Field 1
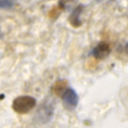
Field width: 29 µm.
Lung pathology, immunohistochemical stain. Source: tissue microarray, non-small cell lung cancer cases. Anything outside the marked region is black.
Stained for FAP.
The region was marked as alveoli.
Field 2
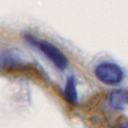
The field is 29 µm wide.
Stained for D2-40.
Predominantly alveoli.
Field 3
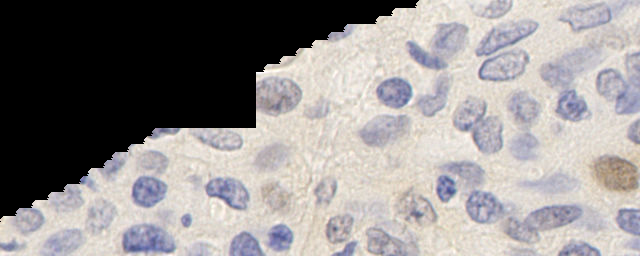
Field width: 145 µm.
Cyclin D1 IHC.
Predominantly tumor.
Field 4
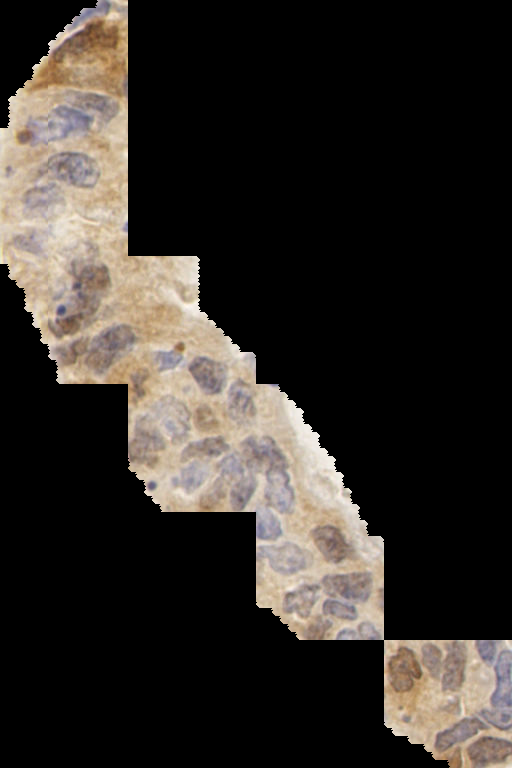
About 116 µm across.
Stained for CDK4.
Tumor.